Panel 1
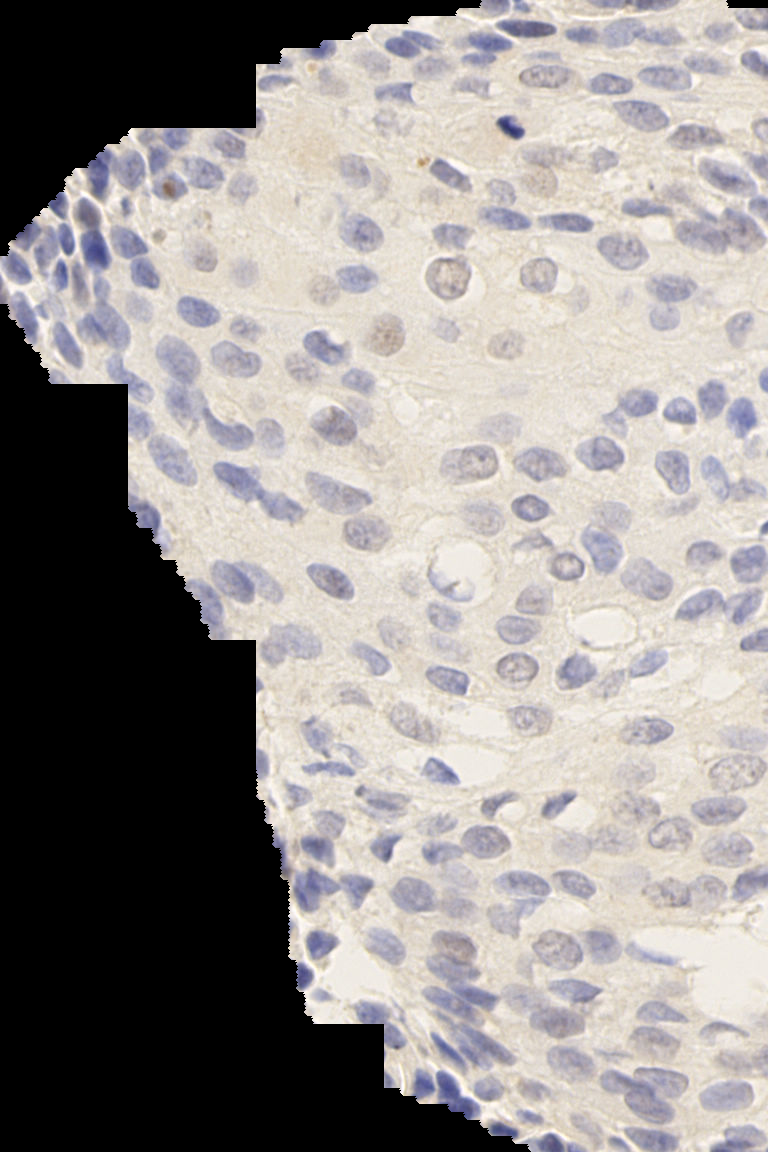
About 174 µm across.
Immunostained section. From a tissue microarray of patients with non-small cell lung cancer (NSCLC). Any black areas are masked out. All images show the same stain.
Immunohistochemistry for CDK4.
{"tissue": "tumor"}
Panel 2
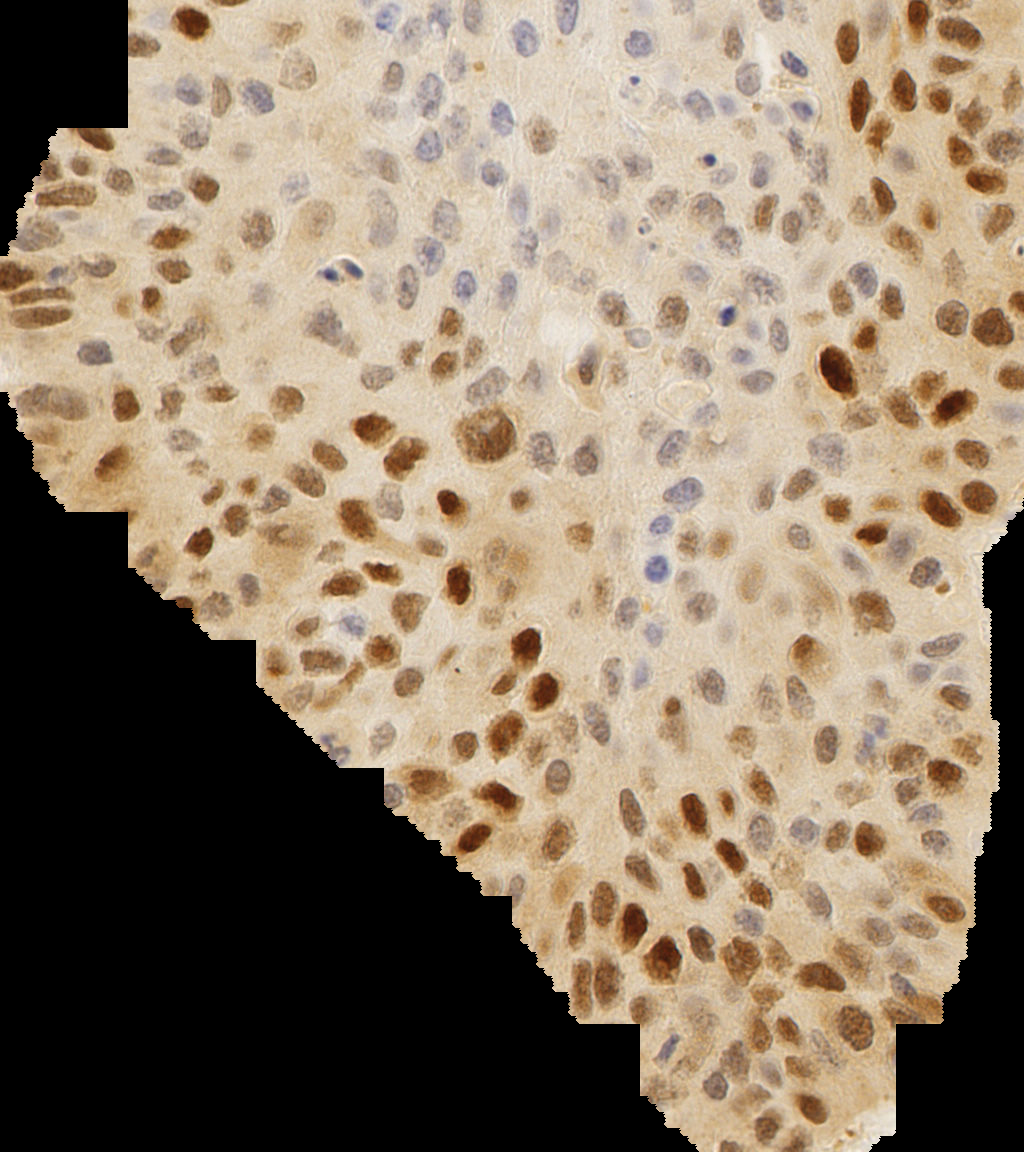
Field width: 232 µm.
{"tissue": "tumor"}